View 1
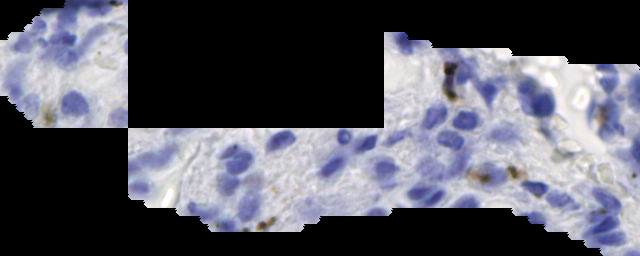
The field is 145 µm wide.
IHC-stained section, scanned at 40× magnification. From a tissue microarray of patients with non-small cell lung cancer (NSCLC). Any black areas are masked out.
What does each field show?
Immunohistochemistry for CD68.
Alveolar tissue.
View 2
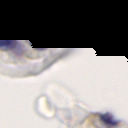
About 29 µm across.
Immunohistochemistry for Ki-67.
Alveolar tissue.